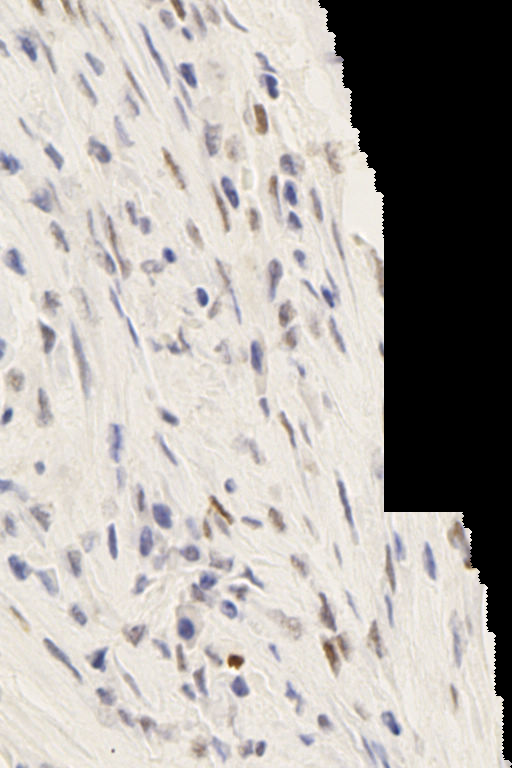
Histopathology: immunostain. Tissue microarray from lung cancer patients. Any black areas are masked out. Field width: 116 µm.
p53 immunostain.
This field shows stroma.